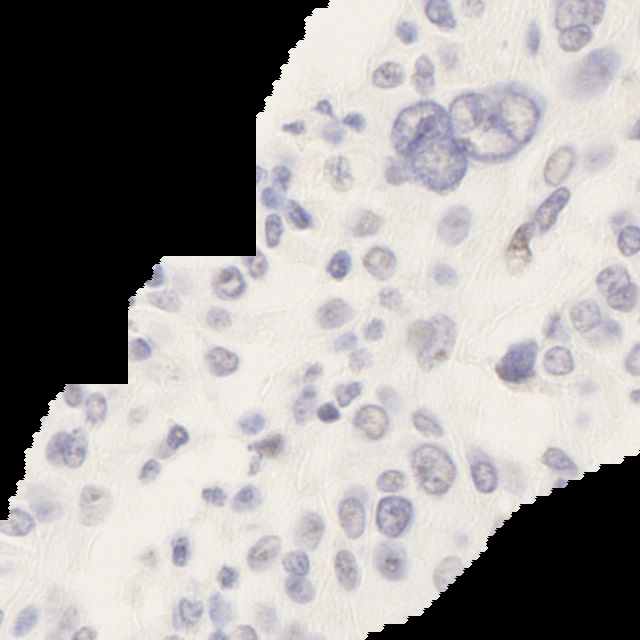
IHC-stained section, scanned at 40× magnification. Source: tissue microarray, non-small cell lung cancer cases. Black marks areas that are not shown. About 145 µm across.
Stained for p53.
The field consists mainly of tumor cells.